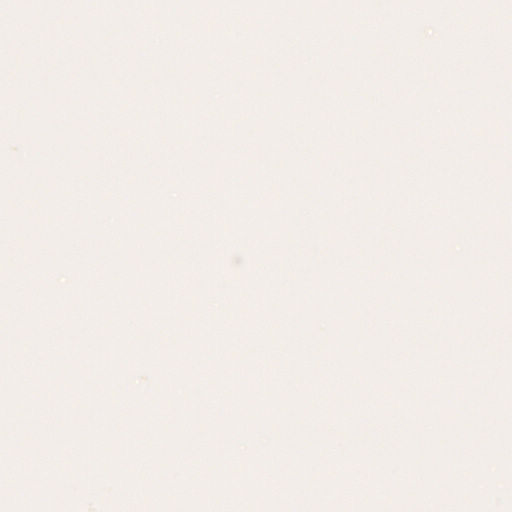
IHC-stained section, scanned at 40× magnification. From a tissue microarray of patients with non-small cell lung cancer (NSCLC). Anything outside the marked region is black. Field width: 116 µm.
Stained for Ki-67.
Background.